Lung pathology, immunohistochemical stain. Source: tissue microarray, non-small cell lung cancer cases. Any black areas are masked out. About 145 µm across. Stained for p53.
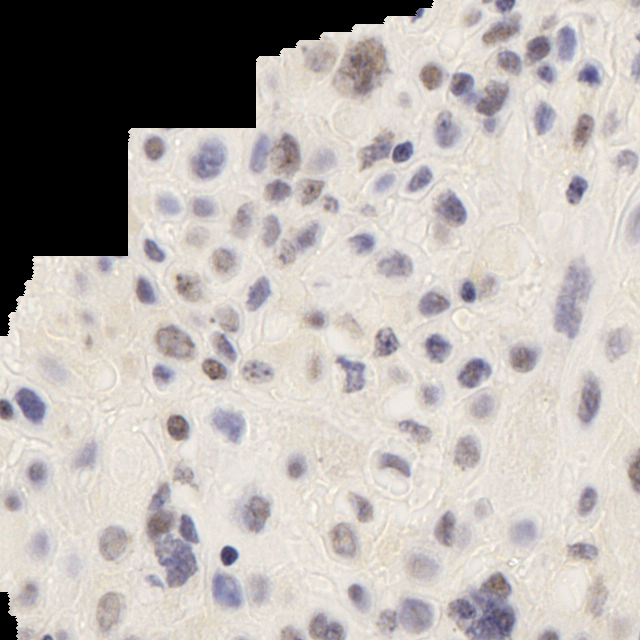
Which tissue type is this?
Tumor tissue.